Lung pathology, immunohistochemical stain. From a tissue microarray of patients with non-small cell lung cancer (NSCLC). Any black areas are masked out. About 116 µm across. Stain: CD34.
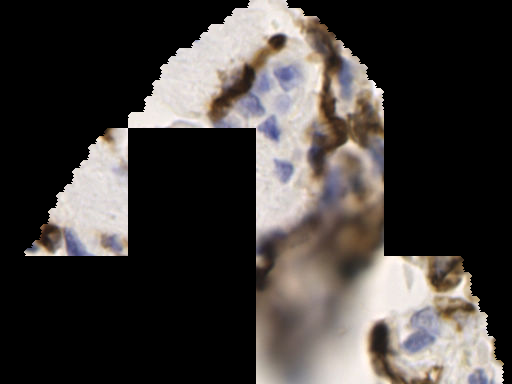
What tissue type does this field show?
Alveolar tissue.